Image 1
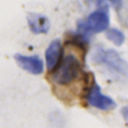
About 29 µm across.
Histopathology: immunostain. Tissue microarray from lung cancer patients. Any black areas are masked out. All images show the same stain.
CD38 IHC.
Predominantly alveoli.
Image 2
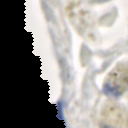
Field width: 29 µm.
The field consists mainly of alveoli.